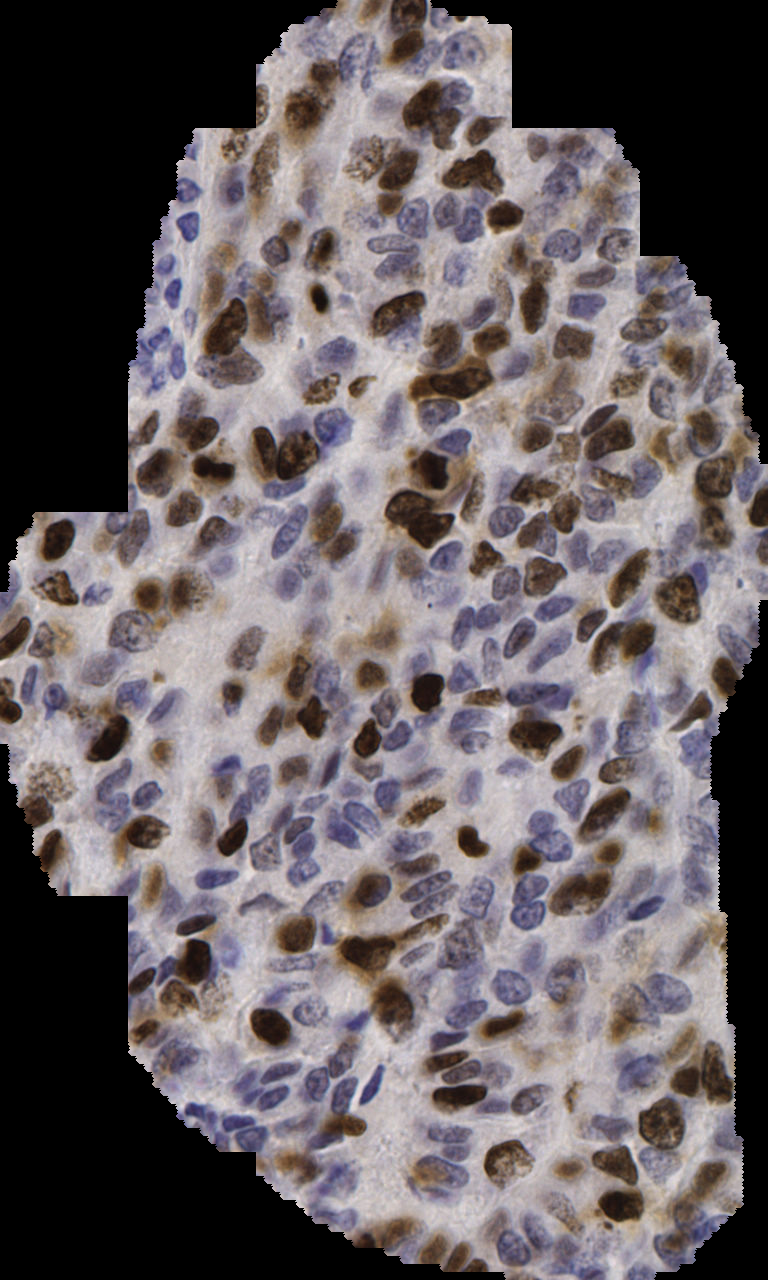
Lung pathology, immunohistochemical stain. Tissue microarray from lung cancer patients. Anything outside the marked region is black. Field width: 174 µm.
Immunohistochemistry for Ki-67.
The field consists mainly of tumor cells.